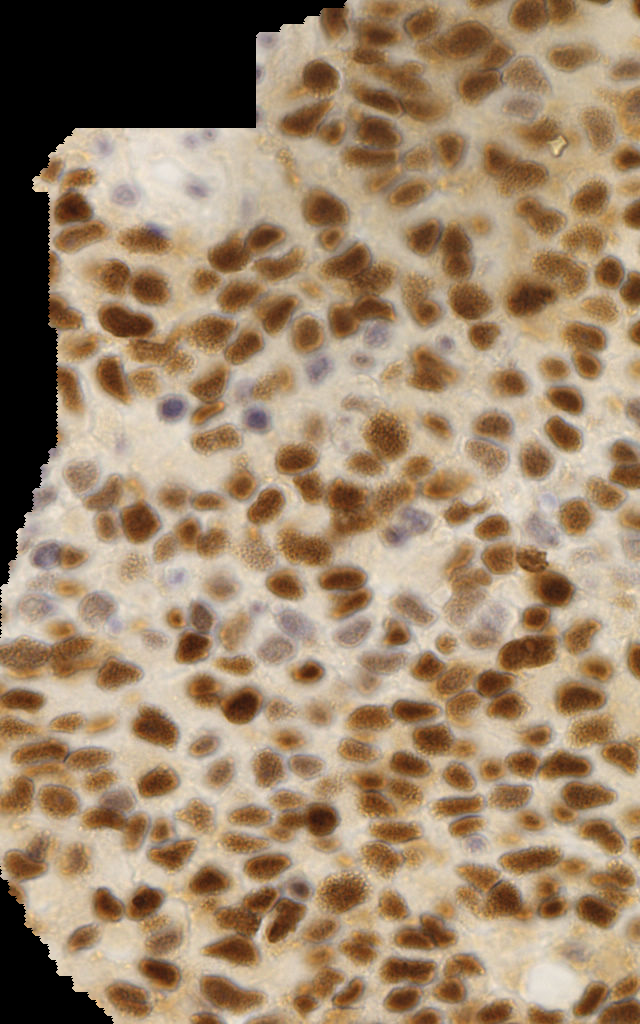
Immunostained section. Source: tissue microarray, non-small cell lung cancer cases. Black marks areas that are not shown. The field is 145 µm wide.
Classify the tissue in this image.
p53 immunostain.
Tumor.